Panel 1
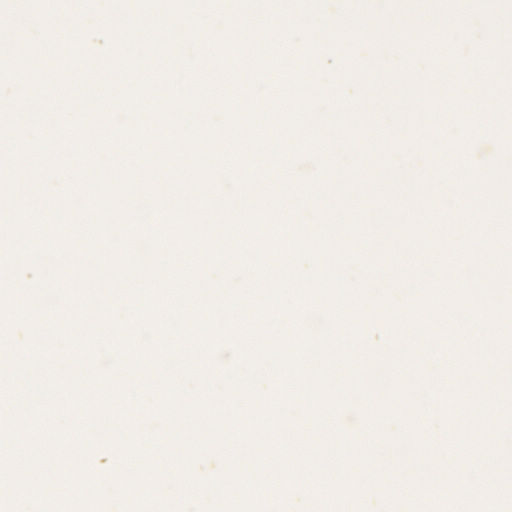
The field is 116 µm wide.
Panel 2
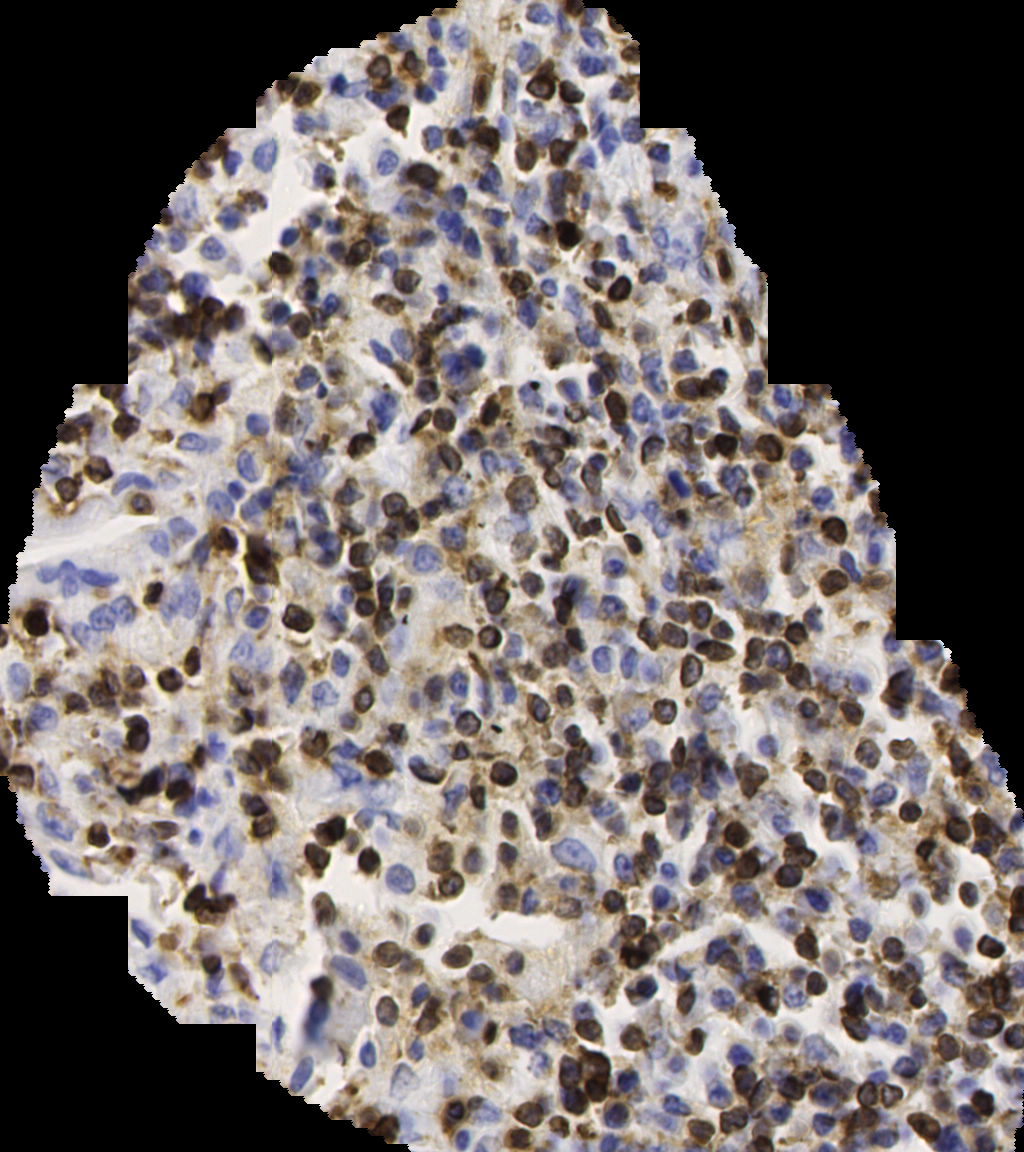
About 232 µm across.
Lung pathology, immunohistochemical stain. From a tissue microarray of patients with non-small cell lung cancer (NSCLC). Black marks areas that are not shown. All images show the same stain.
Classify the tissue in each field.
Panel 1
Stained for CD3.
Background.
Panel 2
Immune cells.